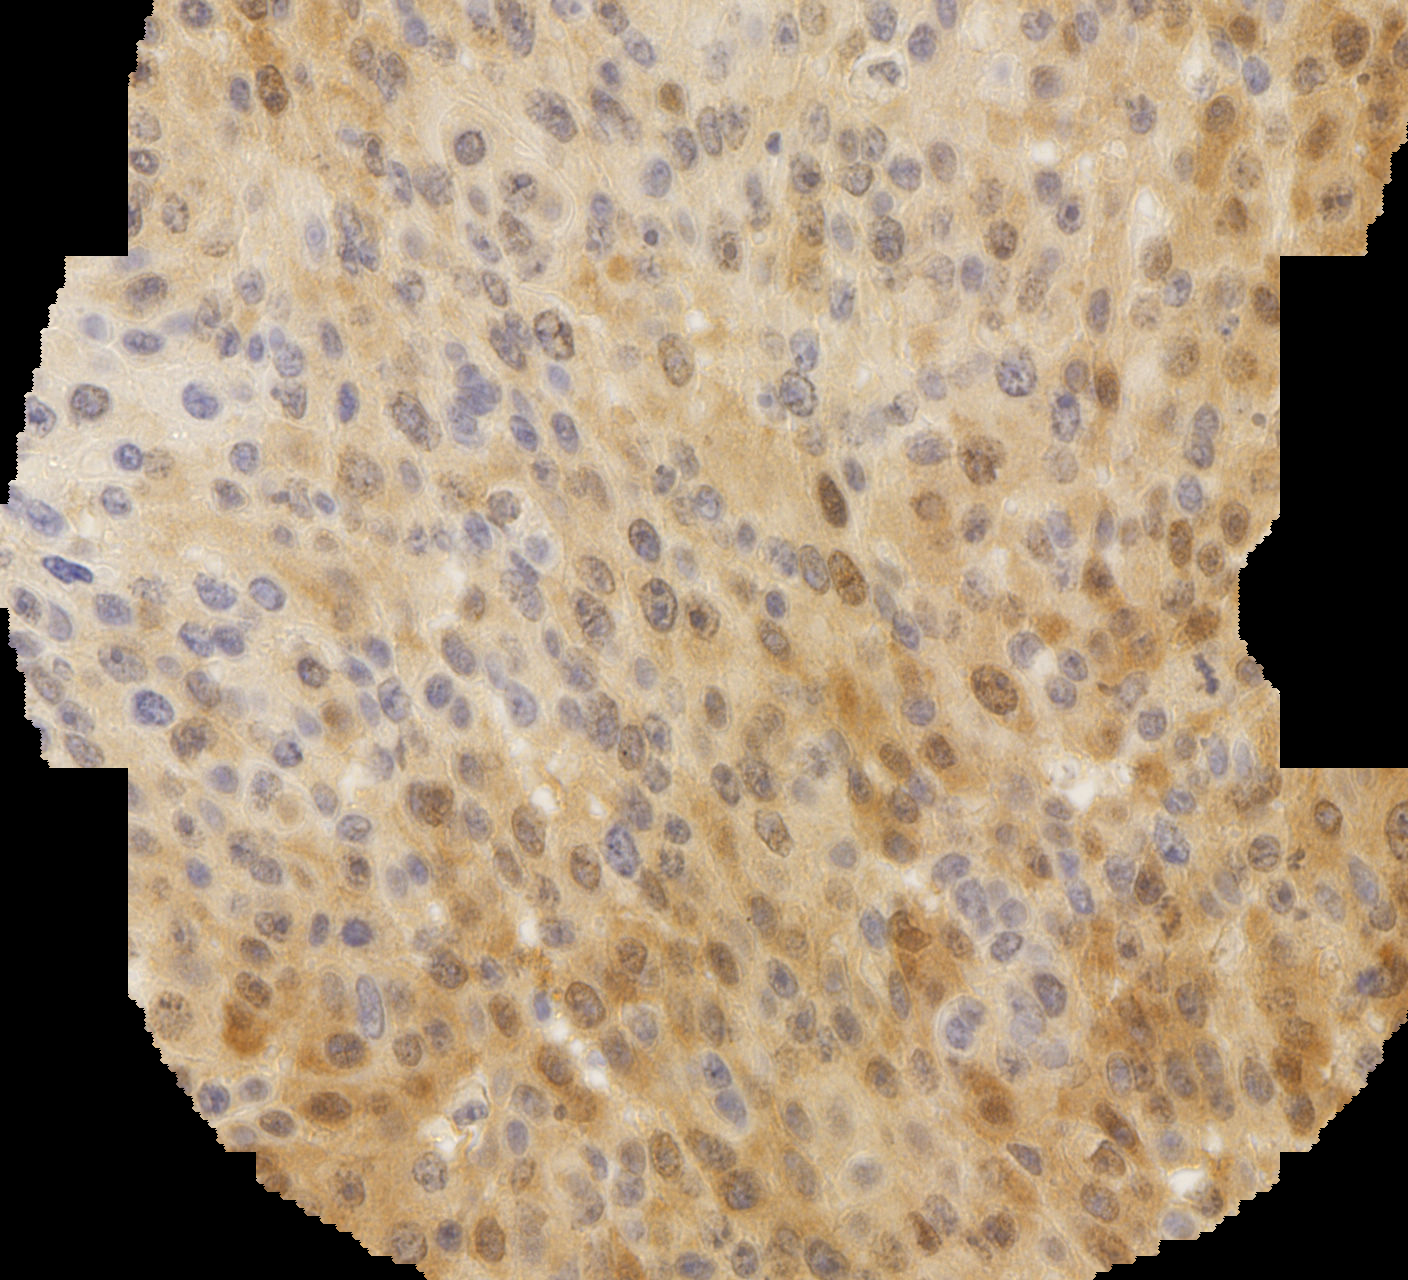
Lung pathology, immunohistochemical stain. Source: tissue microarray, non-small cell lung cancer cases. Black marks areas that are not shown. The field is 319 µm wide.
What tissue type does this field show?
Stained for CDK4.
Tumor cells.